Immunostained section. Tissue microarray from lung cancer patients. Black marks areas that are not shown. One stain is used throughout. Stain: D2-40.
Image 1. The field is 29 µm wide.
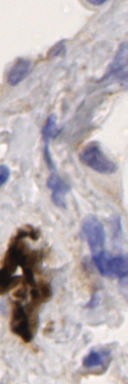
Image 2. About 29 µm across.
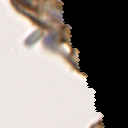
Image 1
Predominantly alveoli.
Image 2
The field consists mainly of alveoli.